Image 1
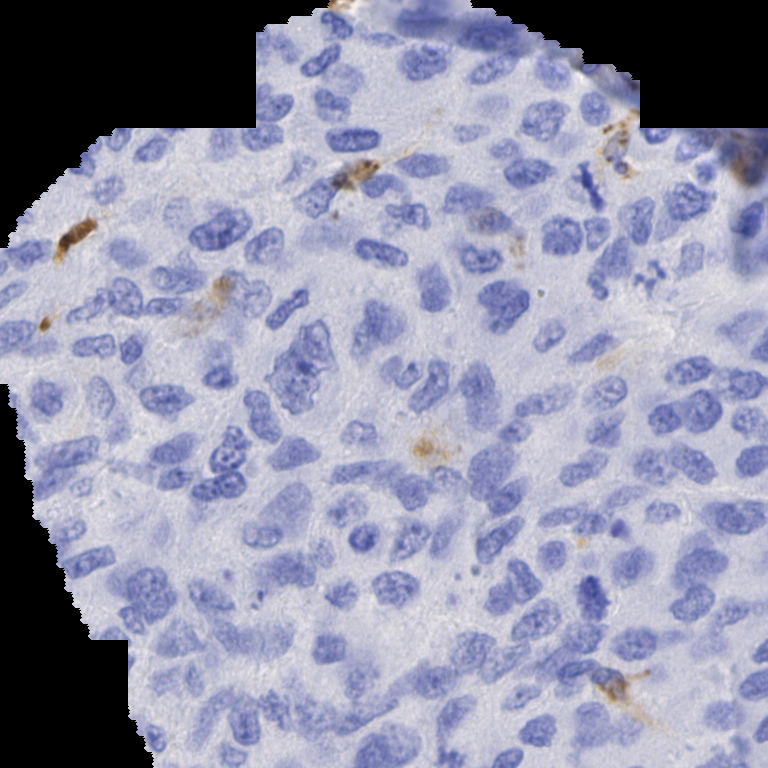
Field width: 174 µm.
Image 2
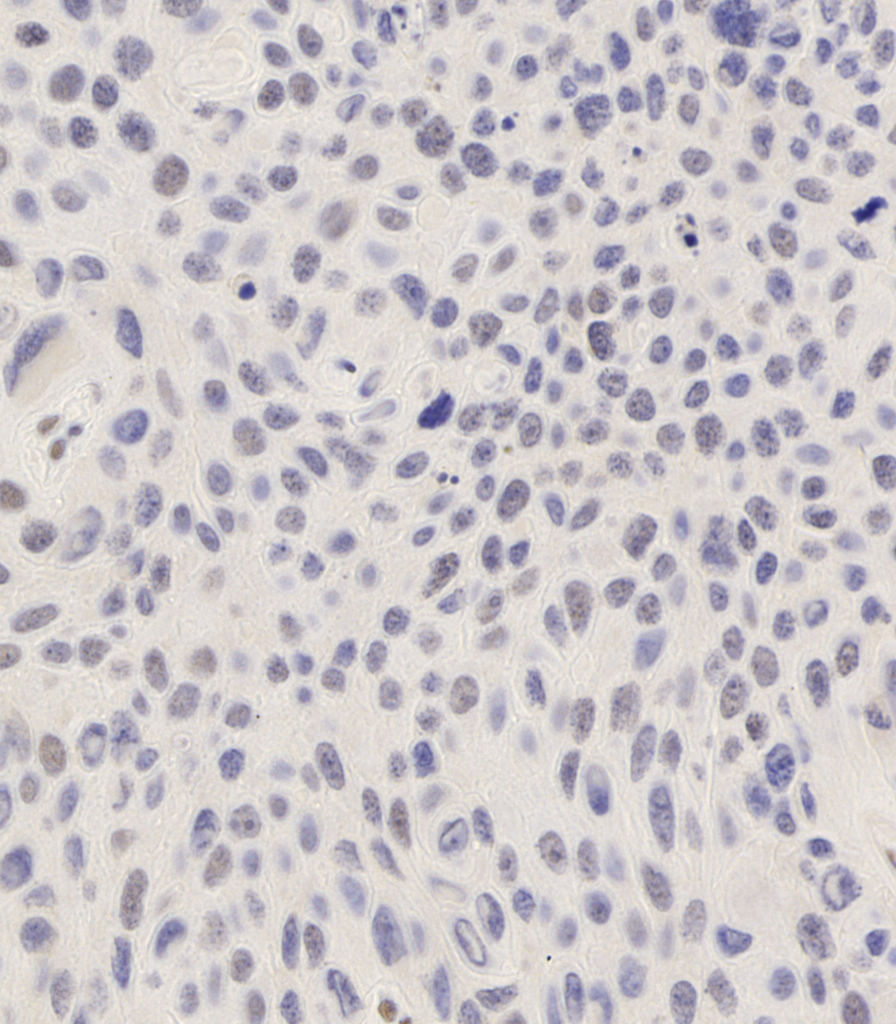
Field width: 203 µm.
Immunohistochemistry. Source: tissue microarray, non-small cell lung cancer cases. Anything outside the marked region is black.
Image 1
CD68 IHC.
This field shows tumor tissue.
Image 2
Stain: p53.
Predominantly tumor tissue.